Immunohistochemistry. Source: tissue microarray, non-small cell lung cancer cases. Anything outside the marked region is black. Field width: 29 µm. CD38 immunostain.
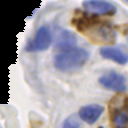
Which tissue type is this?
Alveoli.